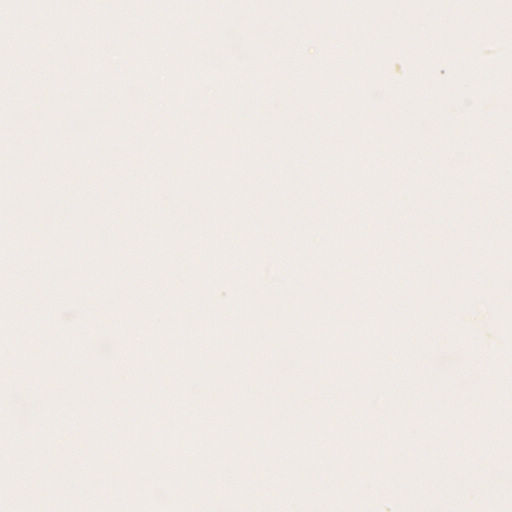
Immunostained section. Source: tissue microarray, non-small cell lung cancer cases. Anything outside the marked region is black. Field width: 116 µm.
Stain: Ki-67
Tissue: background